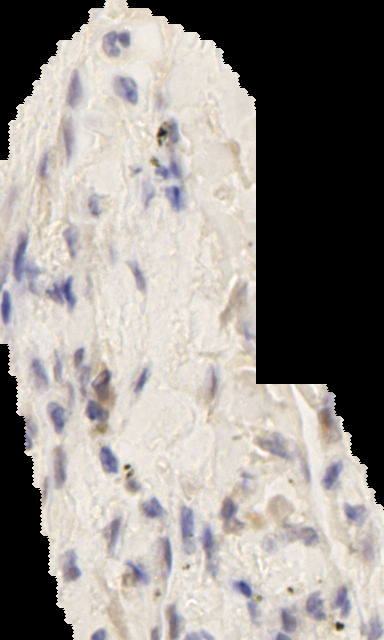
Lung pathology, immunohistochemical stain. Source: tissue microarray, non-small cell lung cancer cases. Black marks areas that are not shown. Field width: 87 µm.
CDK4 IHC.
Predominantly stromal tissue.